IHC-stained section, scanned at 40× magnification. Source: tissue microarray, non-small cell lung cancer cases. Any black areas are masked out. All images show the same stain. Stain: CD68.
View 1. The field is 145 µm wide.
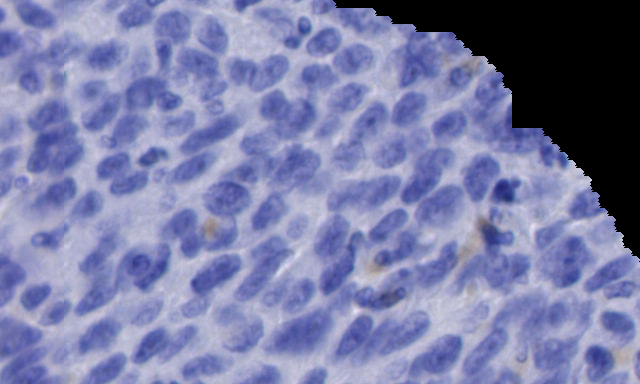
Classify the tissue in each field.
Tumor tissue.
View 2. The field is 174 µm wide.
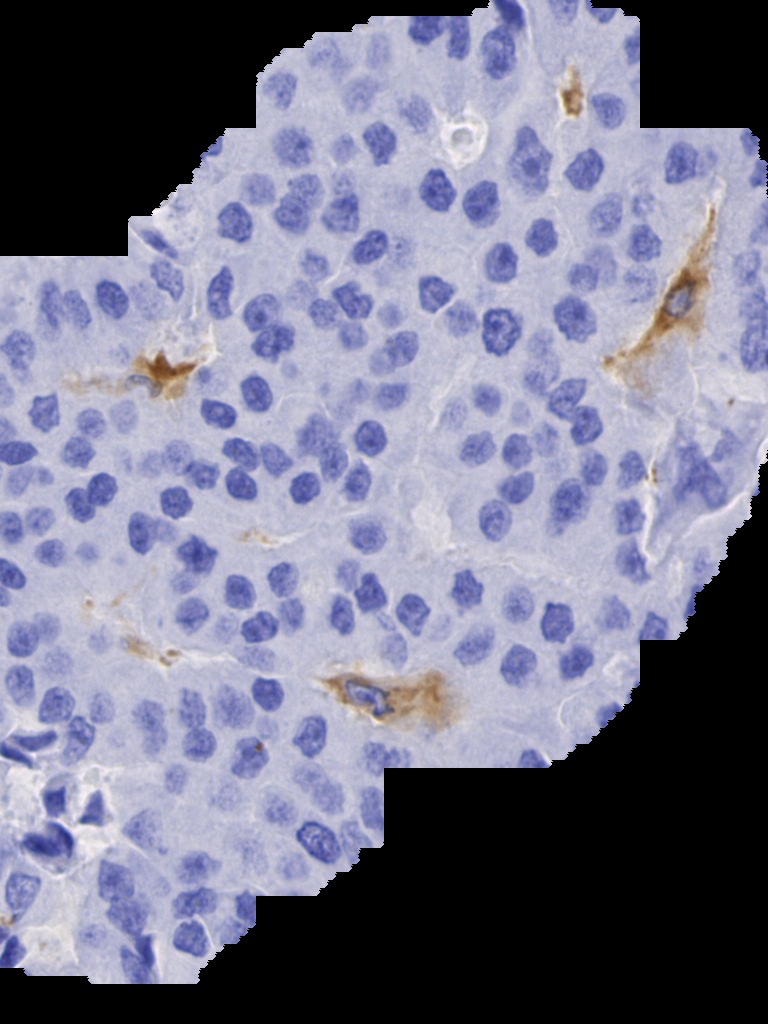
Tumor tissue.